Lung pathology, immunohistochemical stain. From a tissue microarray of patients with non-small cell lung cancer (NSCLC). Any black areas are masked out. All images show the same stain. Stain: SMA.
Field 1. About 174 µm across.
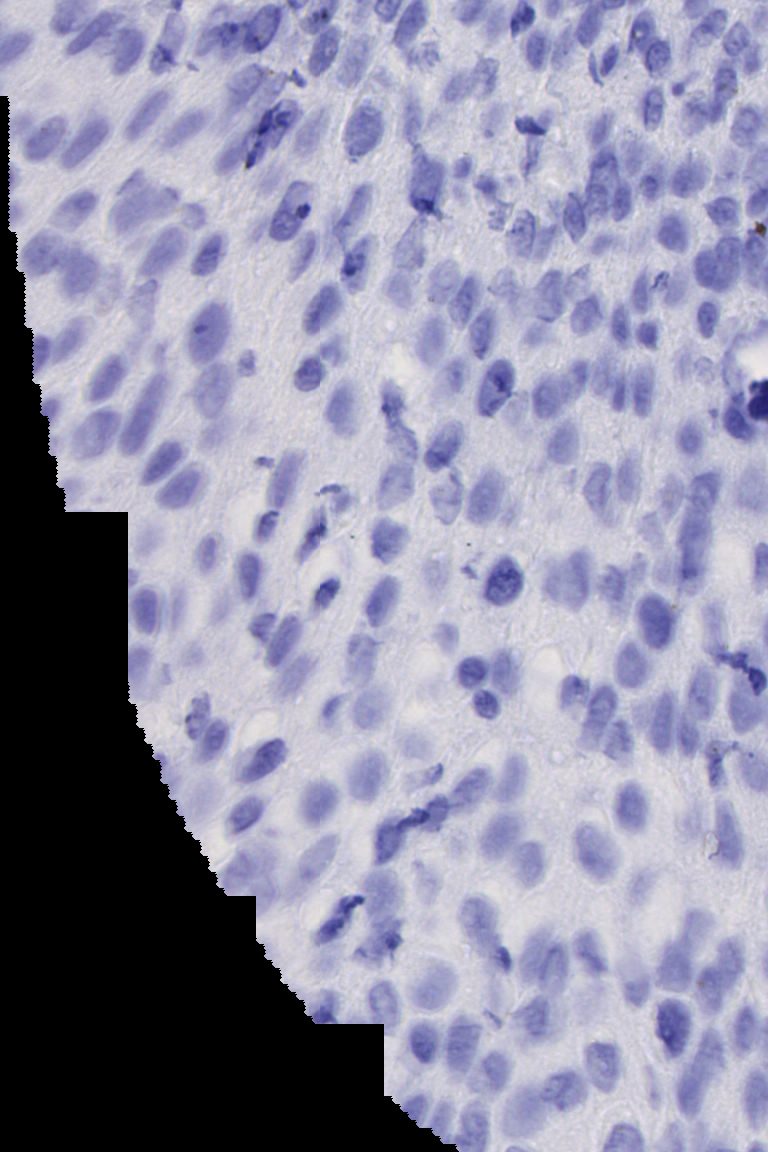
The region was marked as tumor.
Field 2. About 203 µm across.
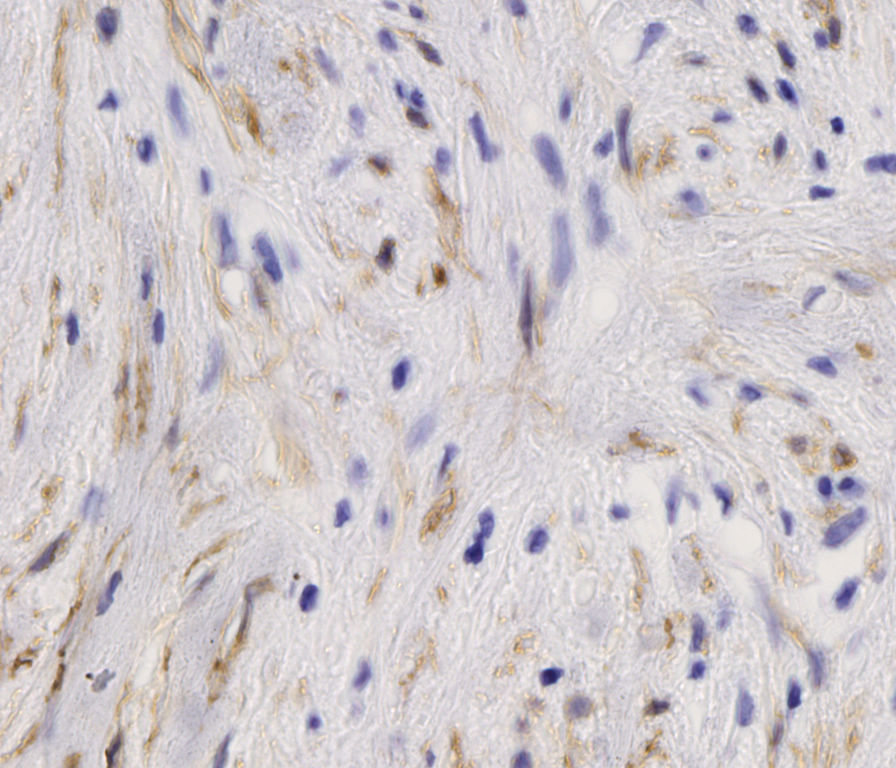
Predominantly stromal tissue.